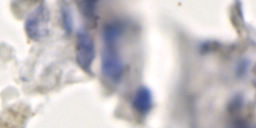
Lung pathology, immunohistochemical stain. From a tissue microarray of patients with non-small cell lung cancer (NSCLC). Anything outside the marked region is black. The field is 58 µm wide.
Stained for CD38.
Tissue type: alveoli.